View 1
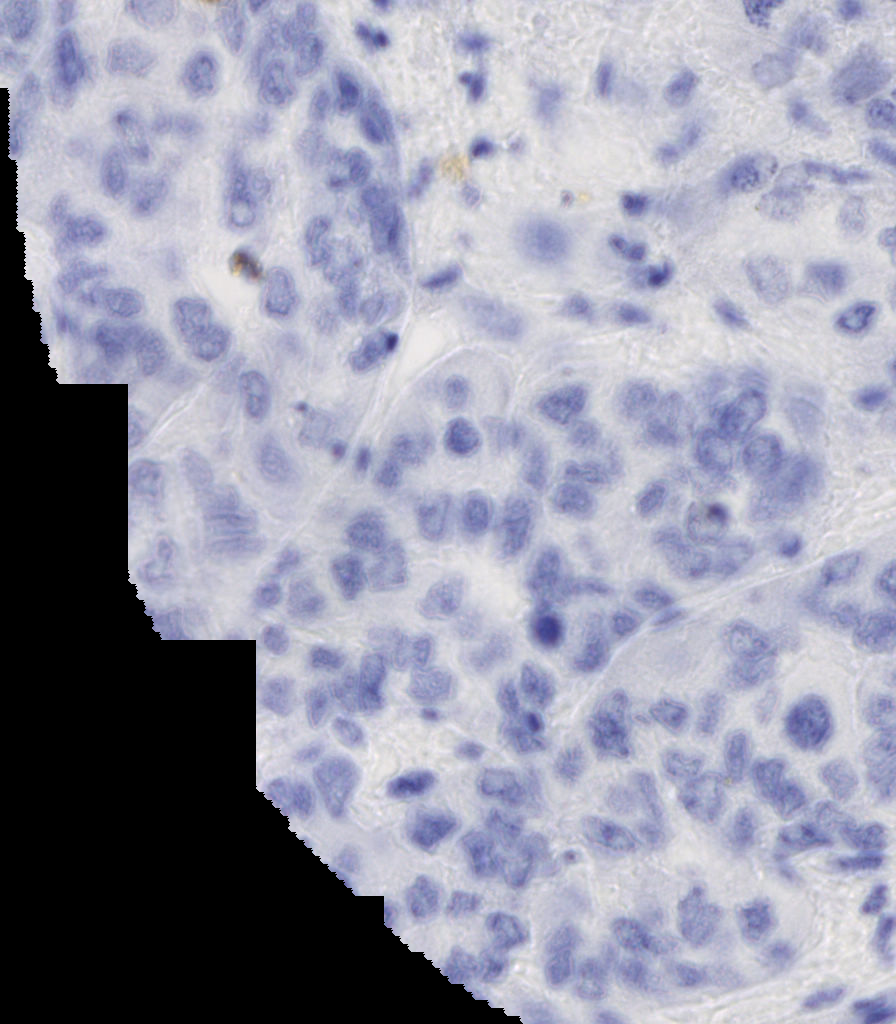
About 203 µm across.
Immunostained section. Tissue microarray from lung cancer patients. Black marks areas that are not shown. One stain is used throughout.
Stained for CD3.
The field consists mainly of tumor cells.
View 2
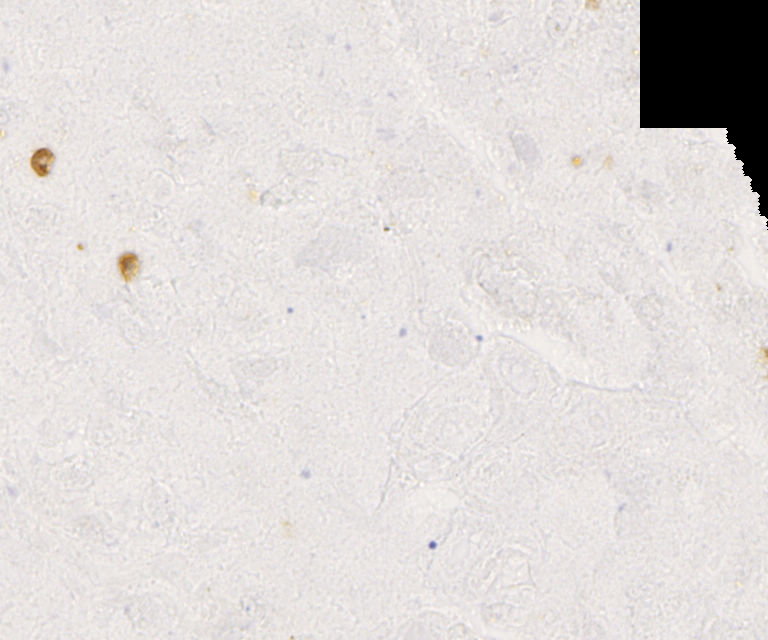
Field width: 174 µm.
This field shows necrosis.
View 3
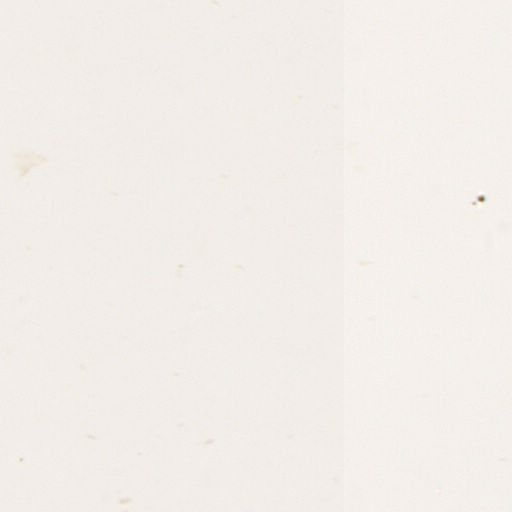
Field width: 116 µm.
Tissue type: background.
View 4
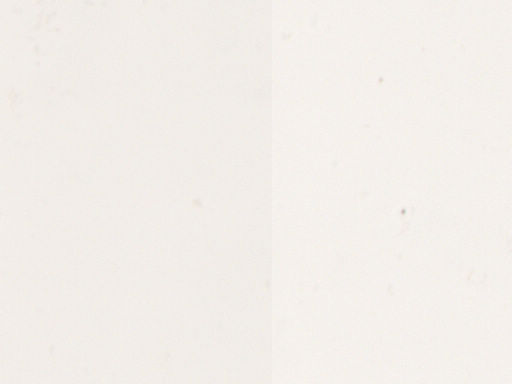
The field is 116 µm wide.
Tissue type: background.